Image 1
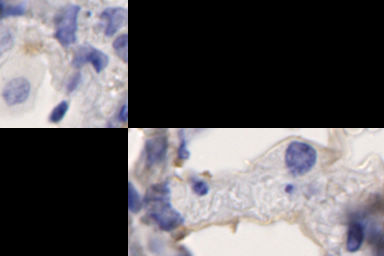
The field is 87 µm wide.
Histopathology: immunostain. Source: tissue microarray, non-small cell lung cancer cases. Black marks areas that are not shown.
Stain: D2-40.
The region was marked as alveoli.
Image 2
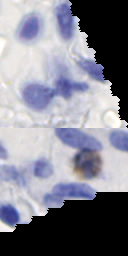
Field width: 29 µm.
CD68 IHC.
The field consists mainly of alveoli.
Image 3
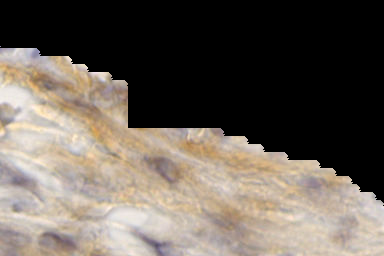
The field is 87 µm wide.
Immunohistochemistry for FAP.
Predominantly stroma.
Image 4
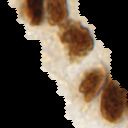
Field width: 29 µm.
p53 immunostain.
Predominantly tumor tissue.